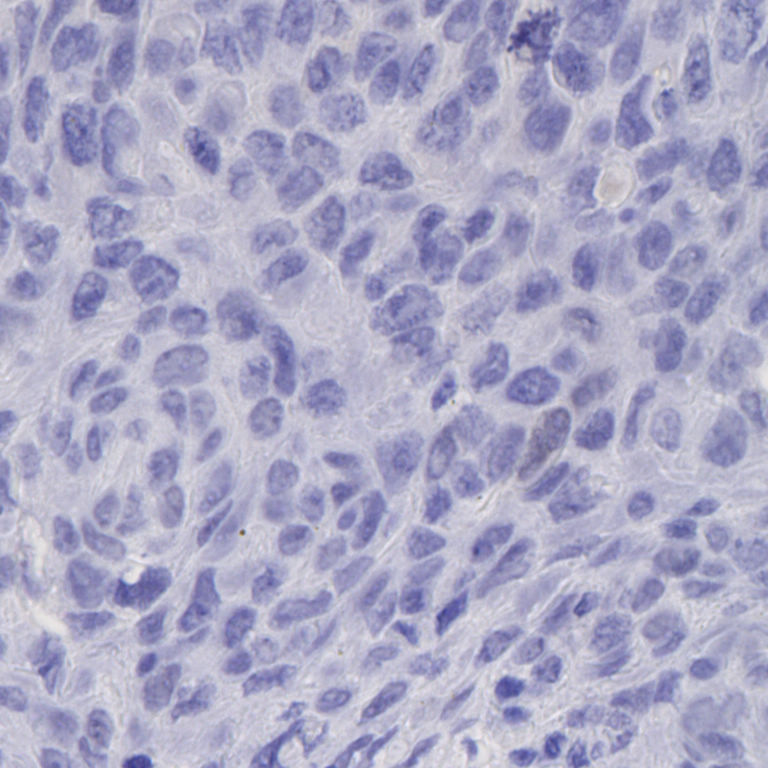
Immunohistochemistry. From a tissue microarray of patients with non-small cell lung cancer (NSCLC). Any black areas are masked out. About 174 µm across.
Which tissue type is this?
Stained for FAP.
Tumor.